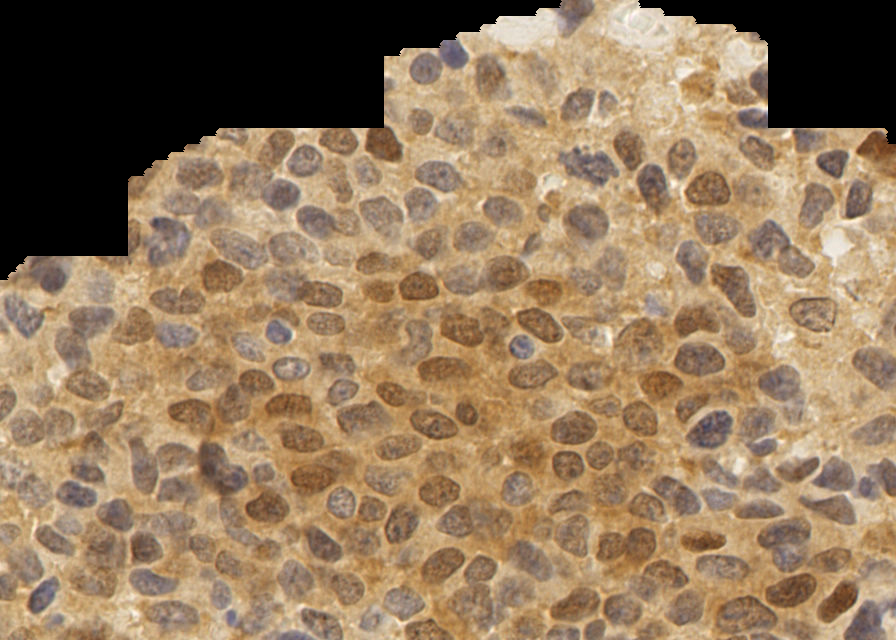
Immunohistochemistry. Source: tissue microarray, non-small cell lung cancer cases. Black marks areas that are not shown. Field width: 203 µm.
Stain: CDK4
Tissue: tumor